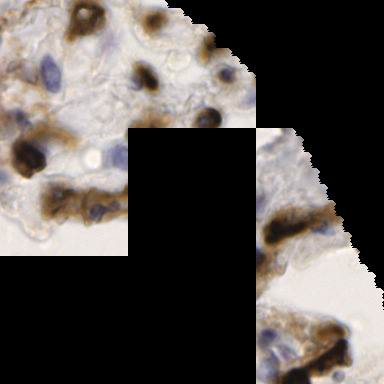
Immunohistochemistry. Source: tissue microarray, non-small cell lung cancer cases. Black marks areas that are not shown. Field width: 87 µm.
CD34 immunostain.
{"tissue": "alveoli"}